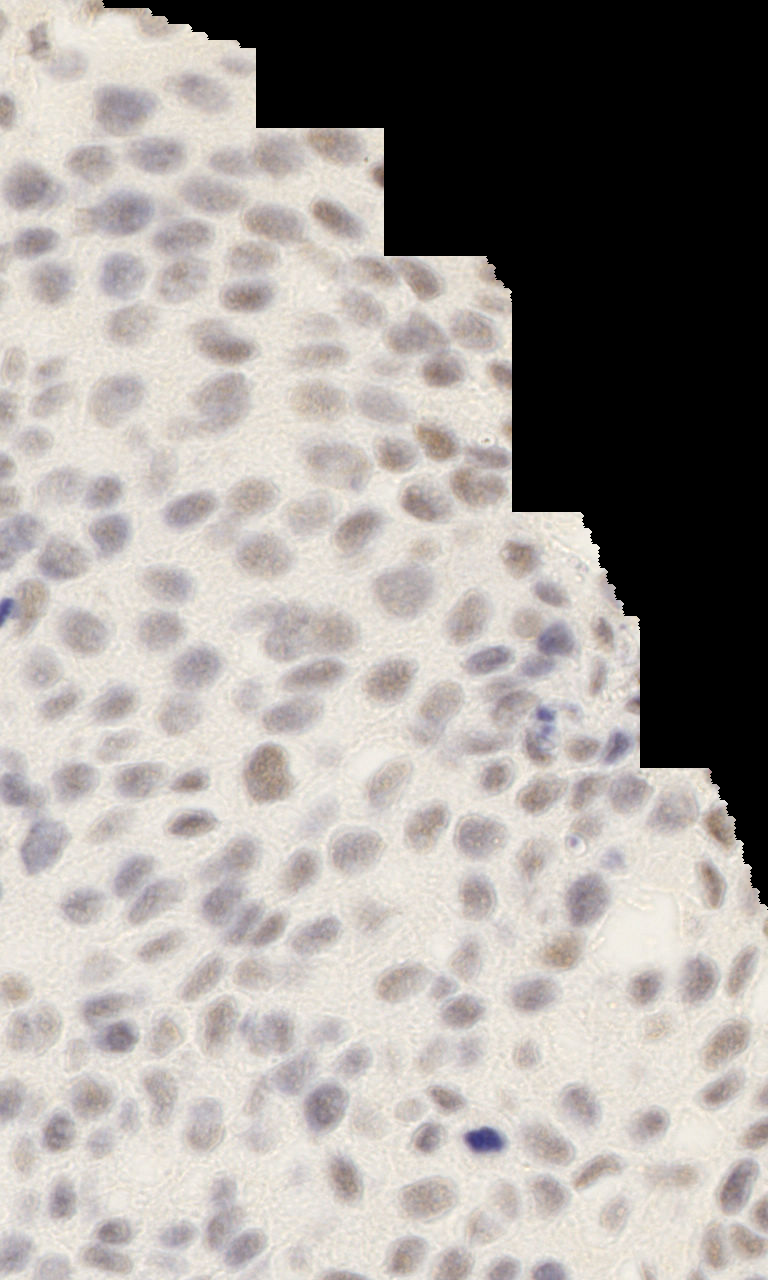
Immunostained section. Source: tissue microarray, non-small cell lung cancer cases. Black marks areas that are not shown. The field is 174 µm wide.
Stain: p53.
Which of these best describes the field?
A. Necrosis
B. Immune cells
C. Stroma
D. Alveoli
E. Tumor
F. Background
E. Tumor